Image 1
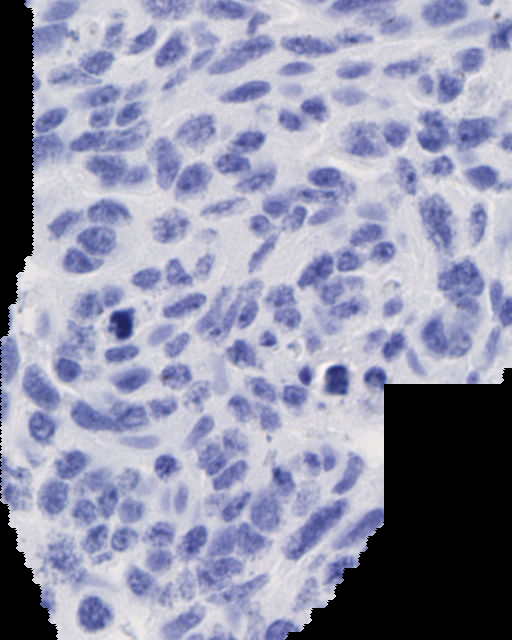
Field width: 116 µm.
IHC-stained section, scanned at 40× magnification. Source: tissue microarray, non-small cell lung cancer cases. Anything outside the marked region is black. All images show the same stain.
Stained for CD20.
Tumor cells.
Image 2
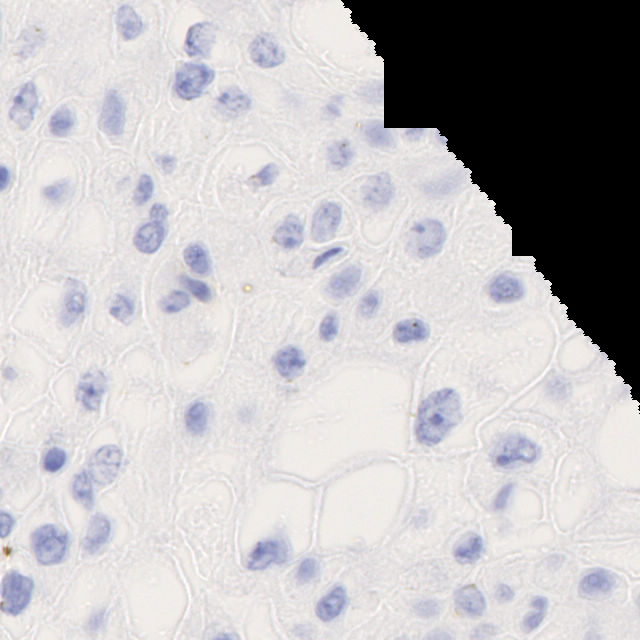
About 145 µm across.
Tissue type: tumor cells.
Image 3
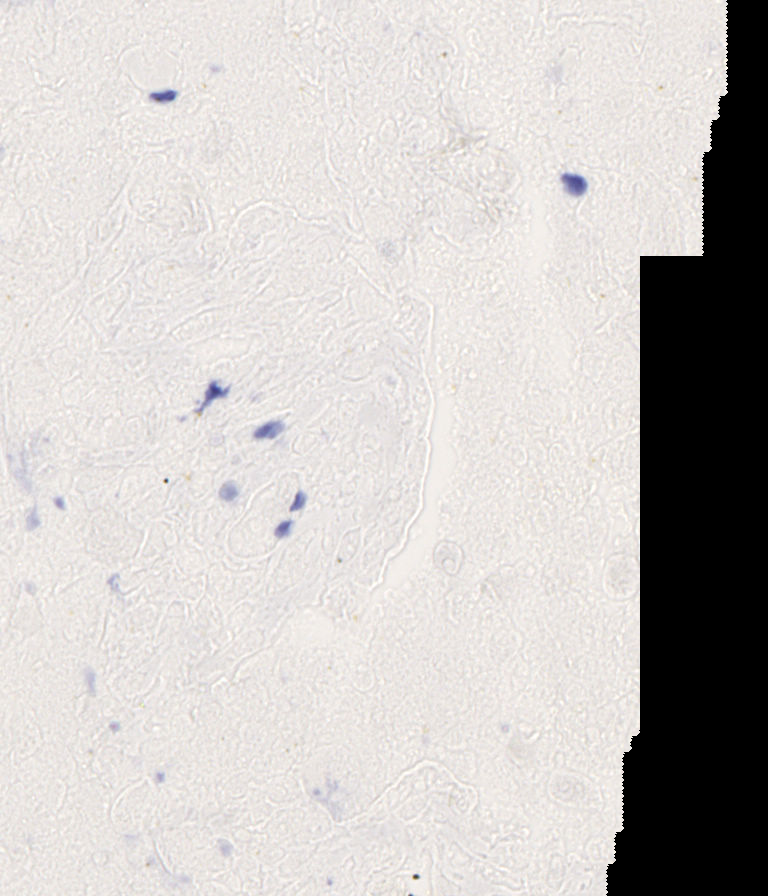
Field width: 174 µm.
This field shows necrosis.